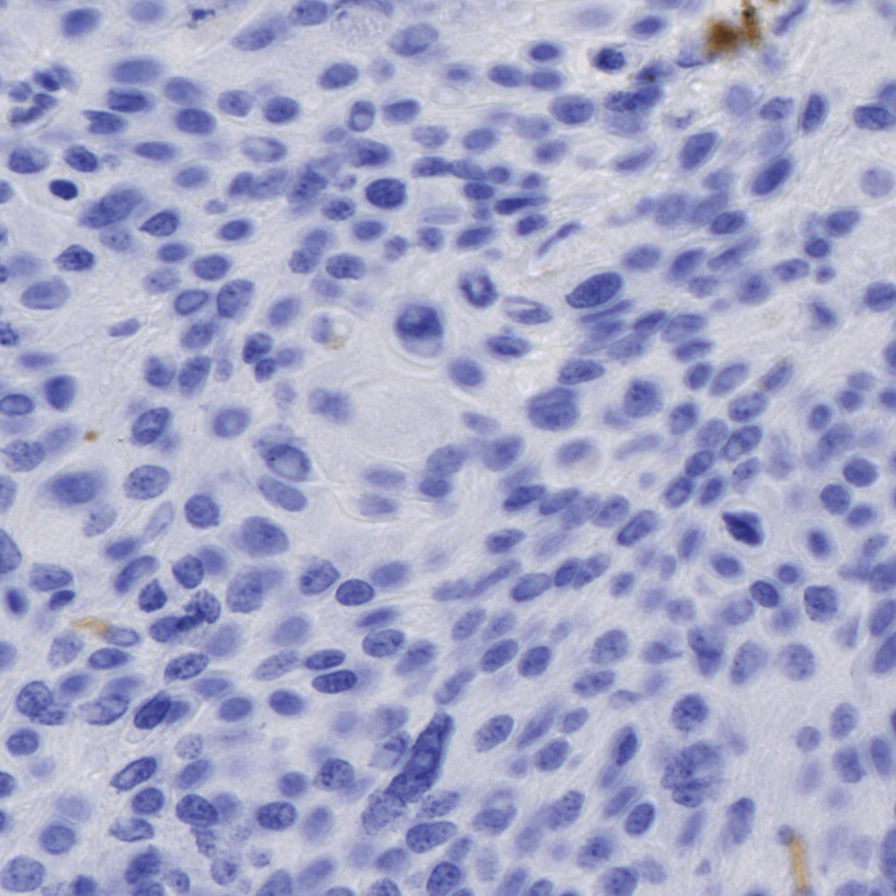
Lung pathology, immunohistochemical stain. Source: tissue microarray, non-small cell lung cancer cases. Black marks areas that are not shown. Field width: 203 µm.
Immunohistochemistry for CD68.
Predominantly tumor tissue.